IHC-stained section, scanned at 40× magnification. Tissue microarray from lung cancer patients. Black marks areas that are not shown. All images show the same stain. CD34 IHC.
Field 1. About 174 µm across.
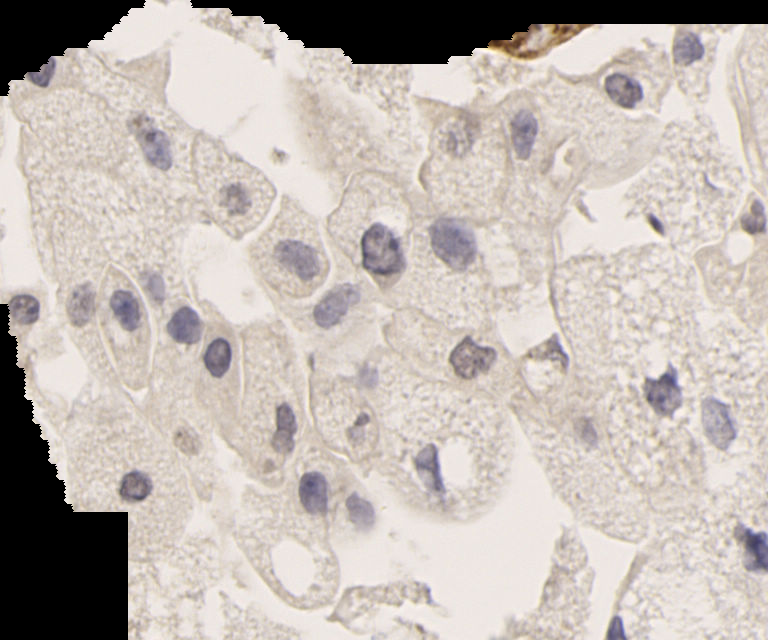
Tissue: tumor
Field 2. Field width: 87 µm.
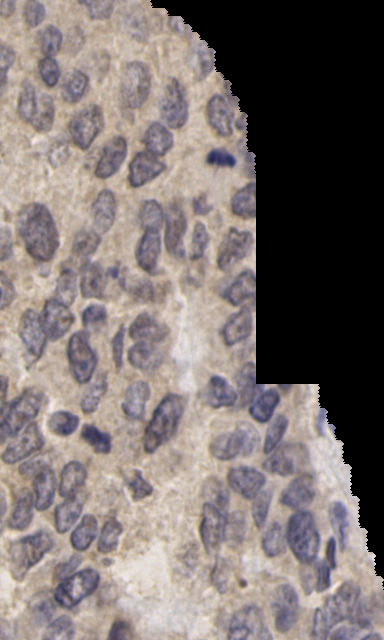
Tissue: tumor